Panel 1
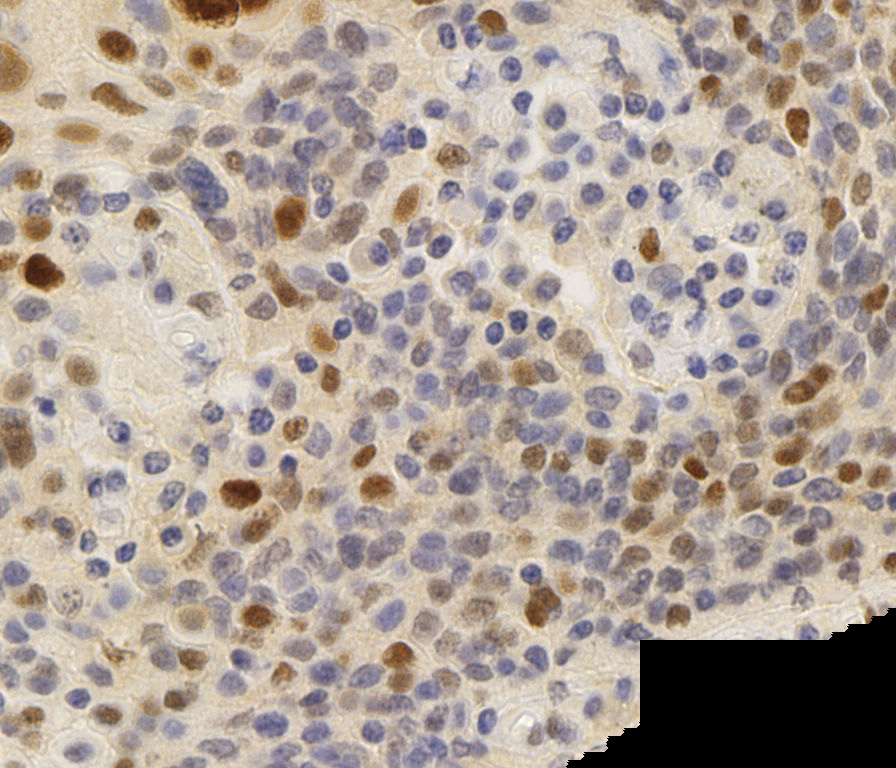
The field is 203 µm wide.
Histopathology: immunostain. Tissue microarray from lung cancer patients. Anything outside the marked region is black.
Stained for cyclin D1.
This field shows tumor tissue.
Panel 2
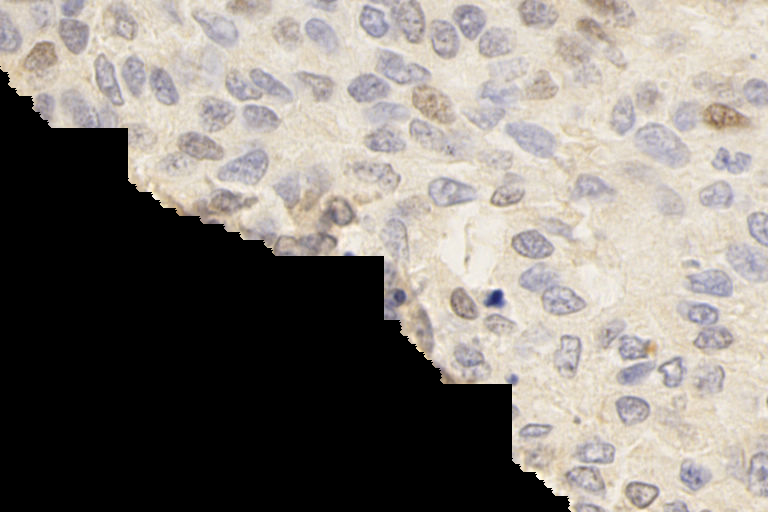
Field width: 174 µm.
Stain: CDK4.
Predominantly tumor tissue.
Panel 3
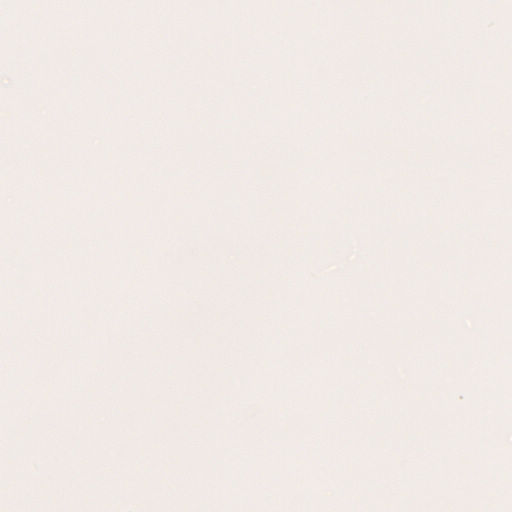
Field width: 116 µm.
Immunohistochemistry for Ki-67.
Background.
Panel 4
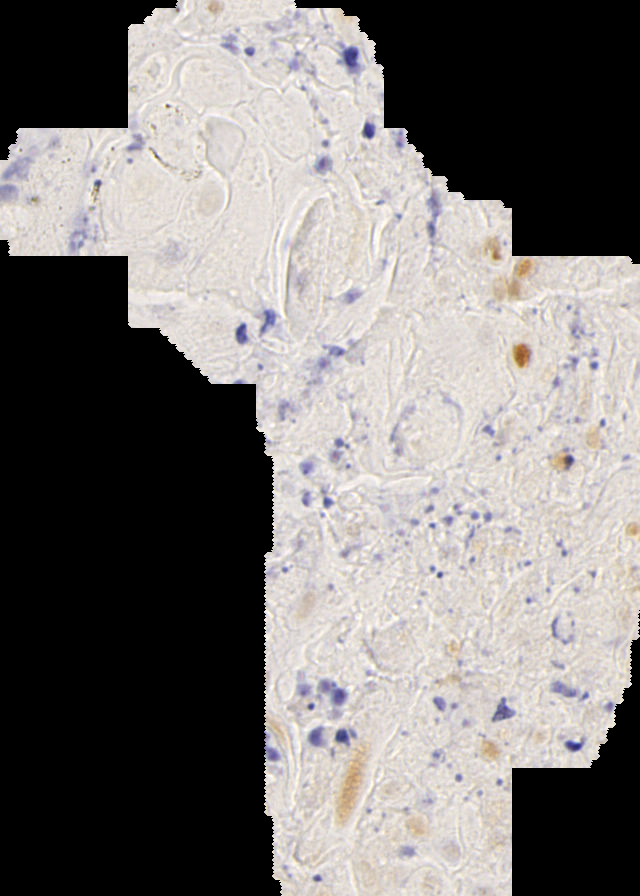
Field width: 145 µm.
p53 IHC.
Tissue type: necrotic tissue.
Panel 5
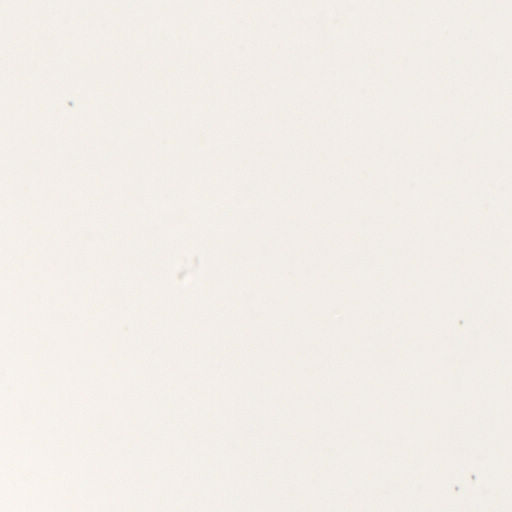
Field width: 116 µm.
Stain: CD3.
Labeled "background".
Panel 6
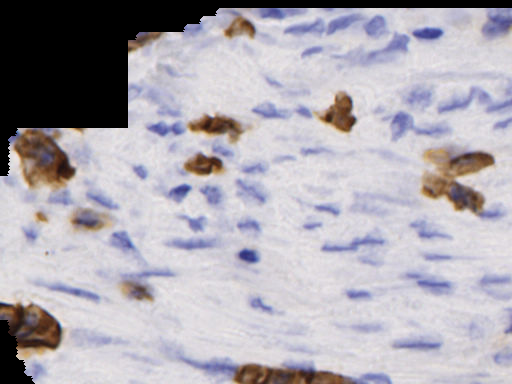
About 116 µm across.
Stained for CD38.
The field consists mainly of stroma.